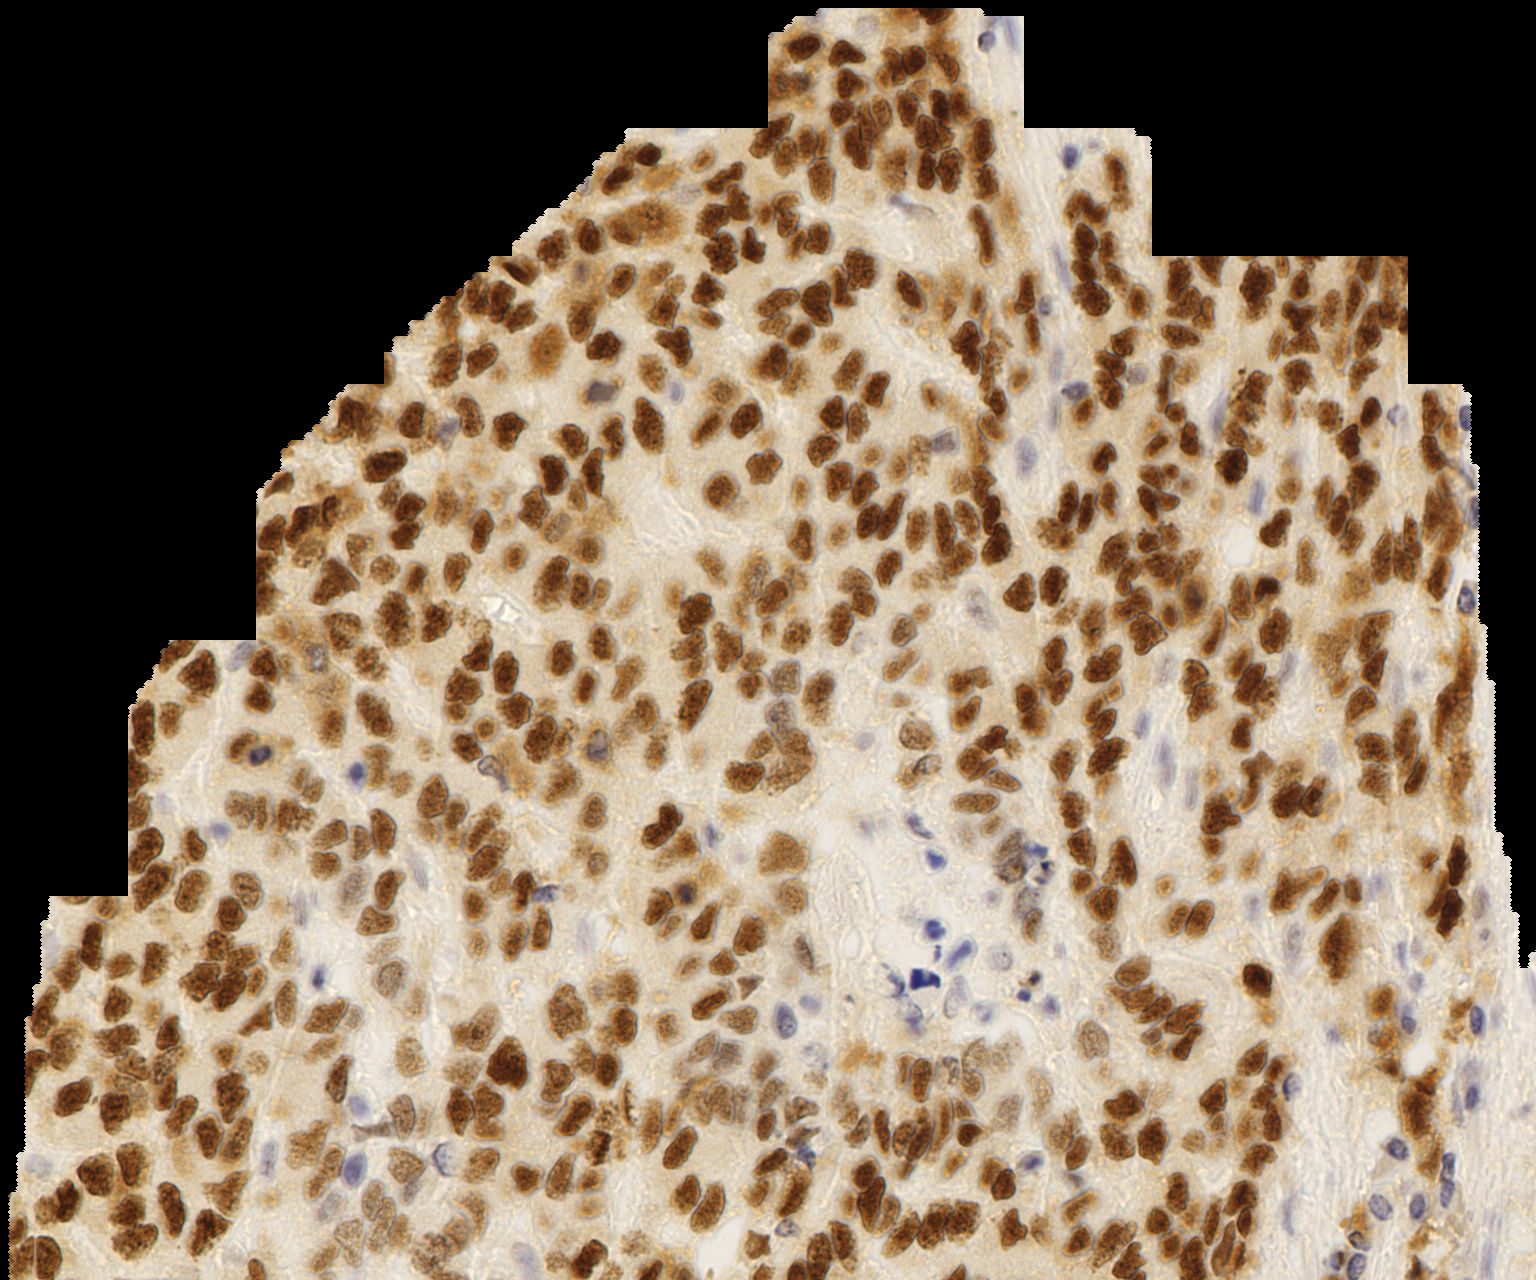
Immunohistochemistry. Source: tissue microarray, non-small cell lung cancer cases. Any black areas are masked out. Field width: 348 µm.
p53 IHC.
Tumor cells.